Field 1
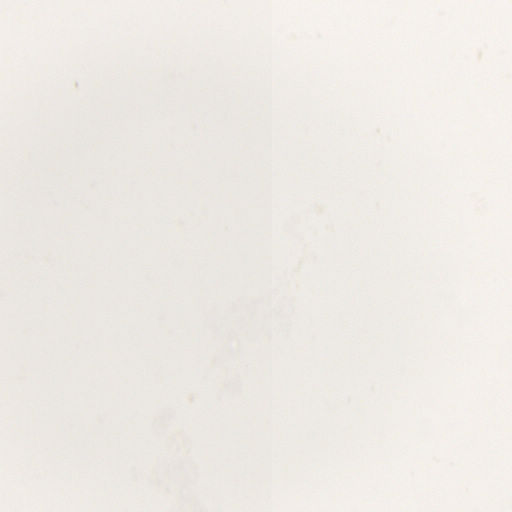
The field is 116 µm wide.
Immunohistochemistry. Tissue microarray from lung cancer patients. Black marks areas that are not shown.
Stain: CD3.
Labeled "background".
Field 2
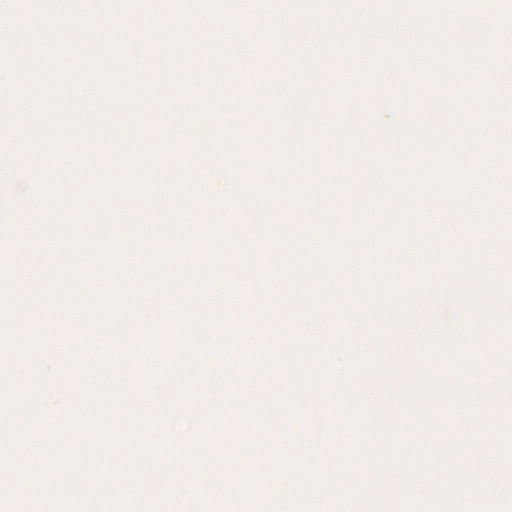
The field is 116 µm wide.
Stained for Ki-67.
Tissue type: background.
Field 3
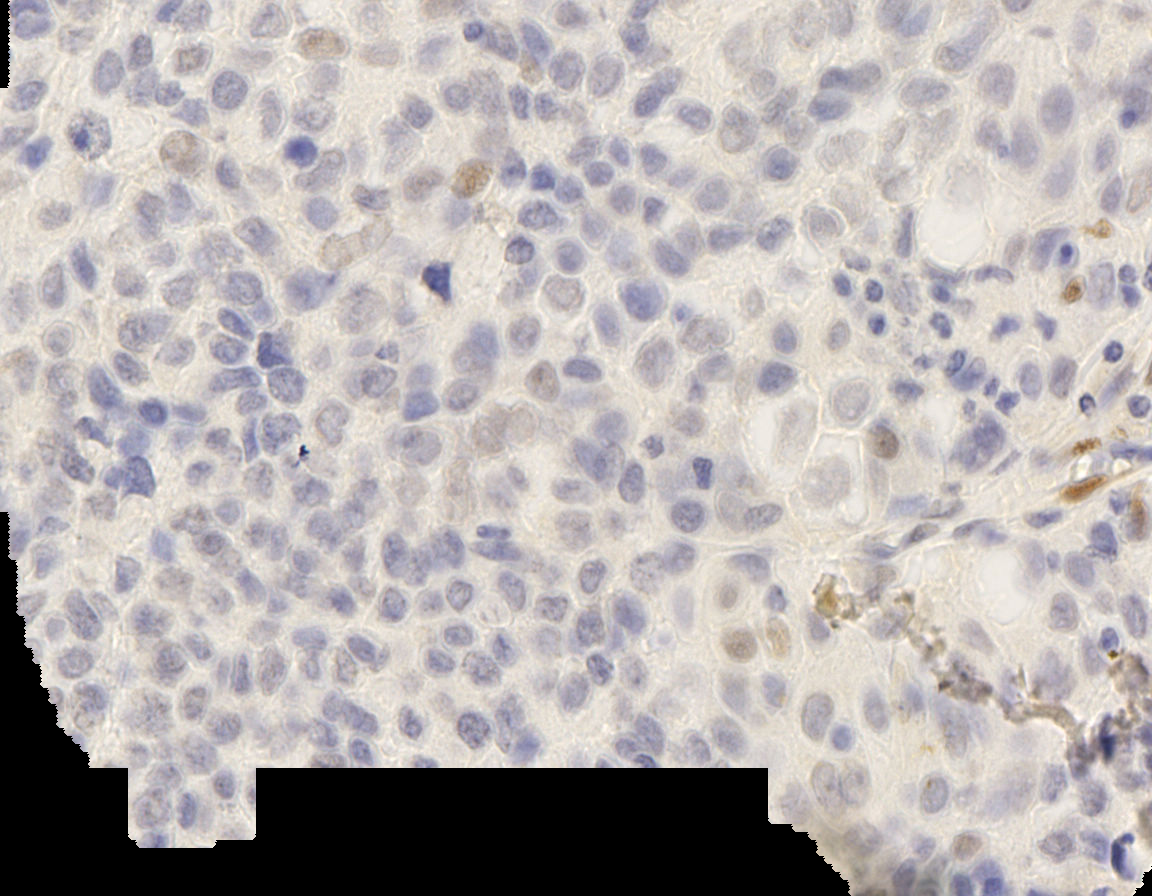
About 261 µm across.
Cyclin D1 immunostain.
This field shows tumor tissue.